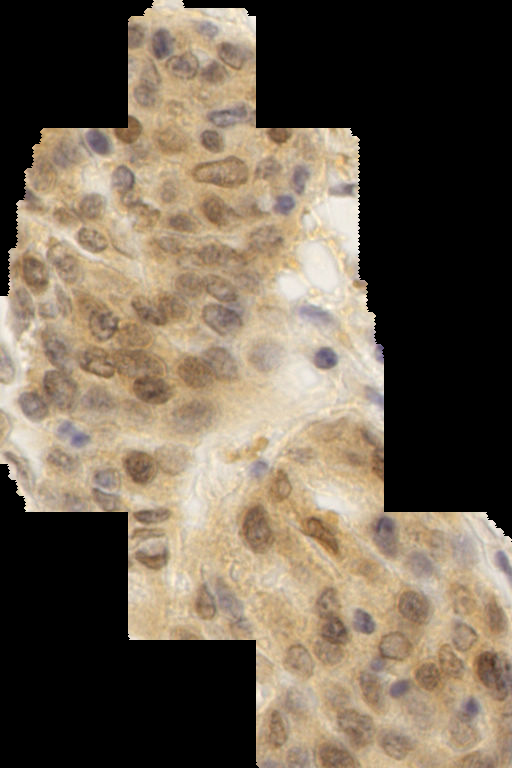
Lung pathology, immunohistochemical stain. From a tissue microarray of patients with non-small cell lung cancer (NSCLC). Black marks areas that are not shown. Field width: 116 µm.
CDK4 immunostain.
The region was marked as tumor.